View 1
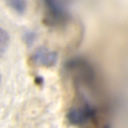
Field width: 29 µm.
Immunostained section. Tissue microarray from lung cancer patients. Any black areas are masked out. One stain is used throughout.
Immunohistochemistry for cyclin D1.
Tissue type: alveolar tissue.
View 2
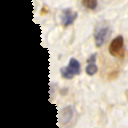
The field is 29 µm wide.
Alveolar tissue.
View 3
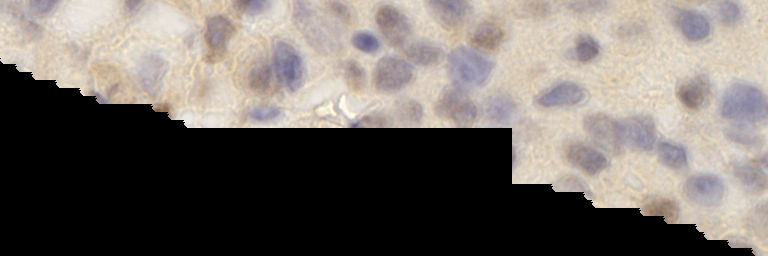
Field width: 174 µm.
This field shows tumor cells.
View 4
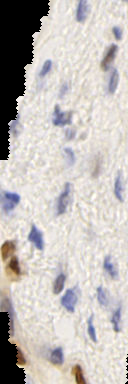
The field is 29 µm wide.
Stromal tissue.
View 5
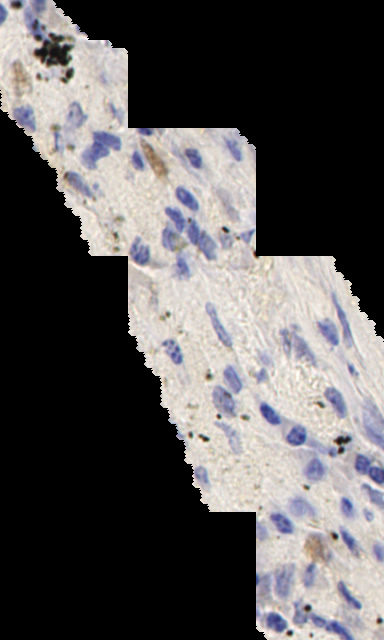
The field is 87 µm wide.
Predominantly stromal tissue.
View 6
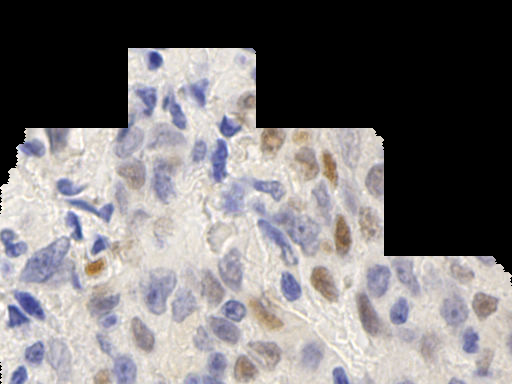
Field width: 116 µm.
Predominantly tumor cells.